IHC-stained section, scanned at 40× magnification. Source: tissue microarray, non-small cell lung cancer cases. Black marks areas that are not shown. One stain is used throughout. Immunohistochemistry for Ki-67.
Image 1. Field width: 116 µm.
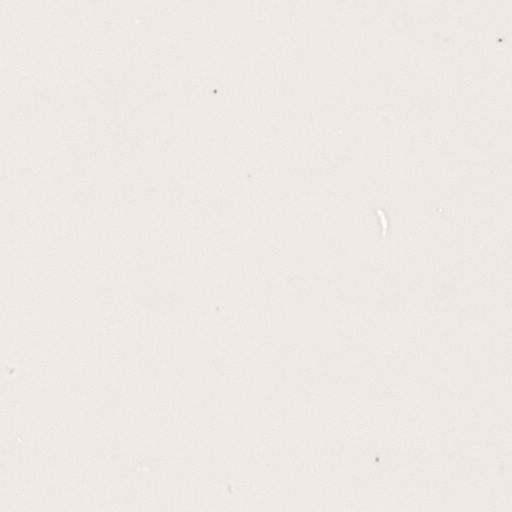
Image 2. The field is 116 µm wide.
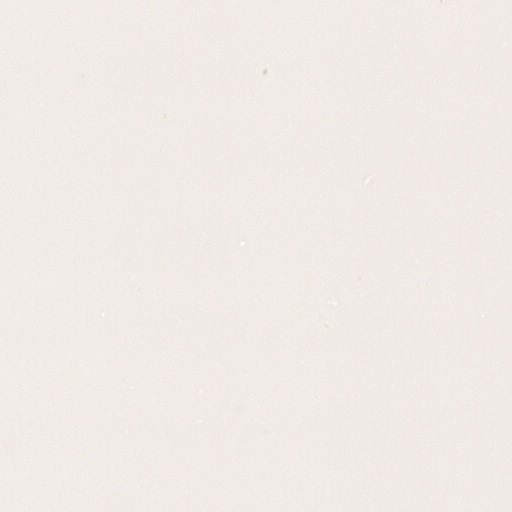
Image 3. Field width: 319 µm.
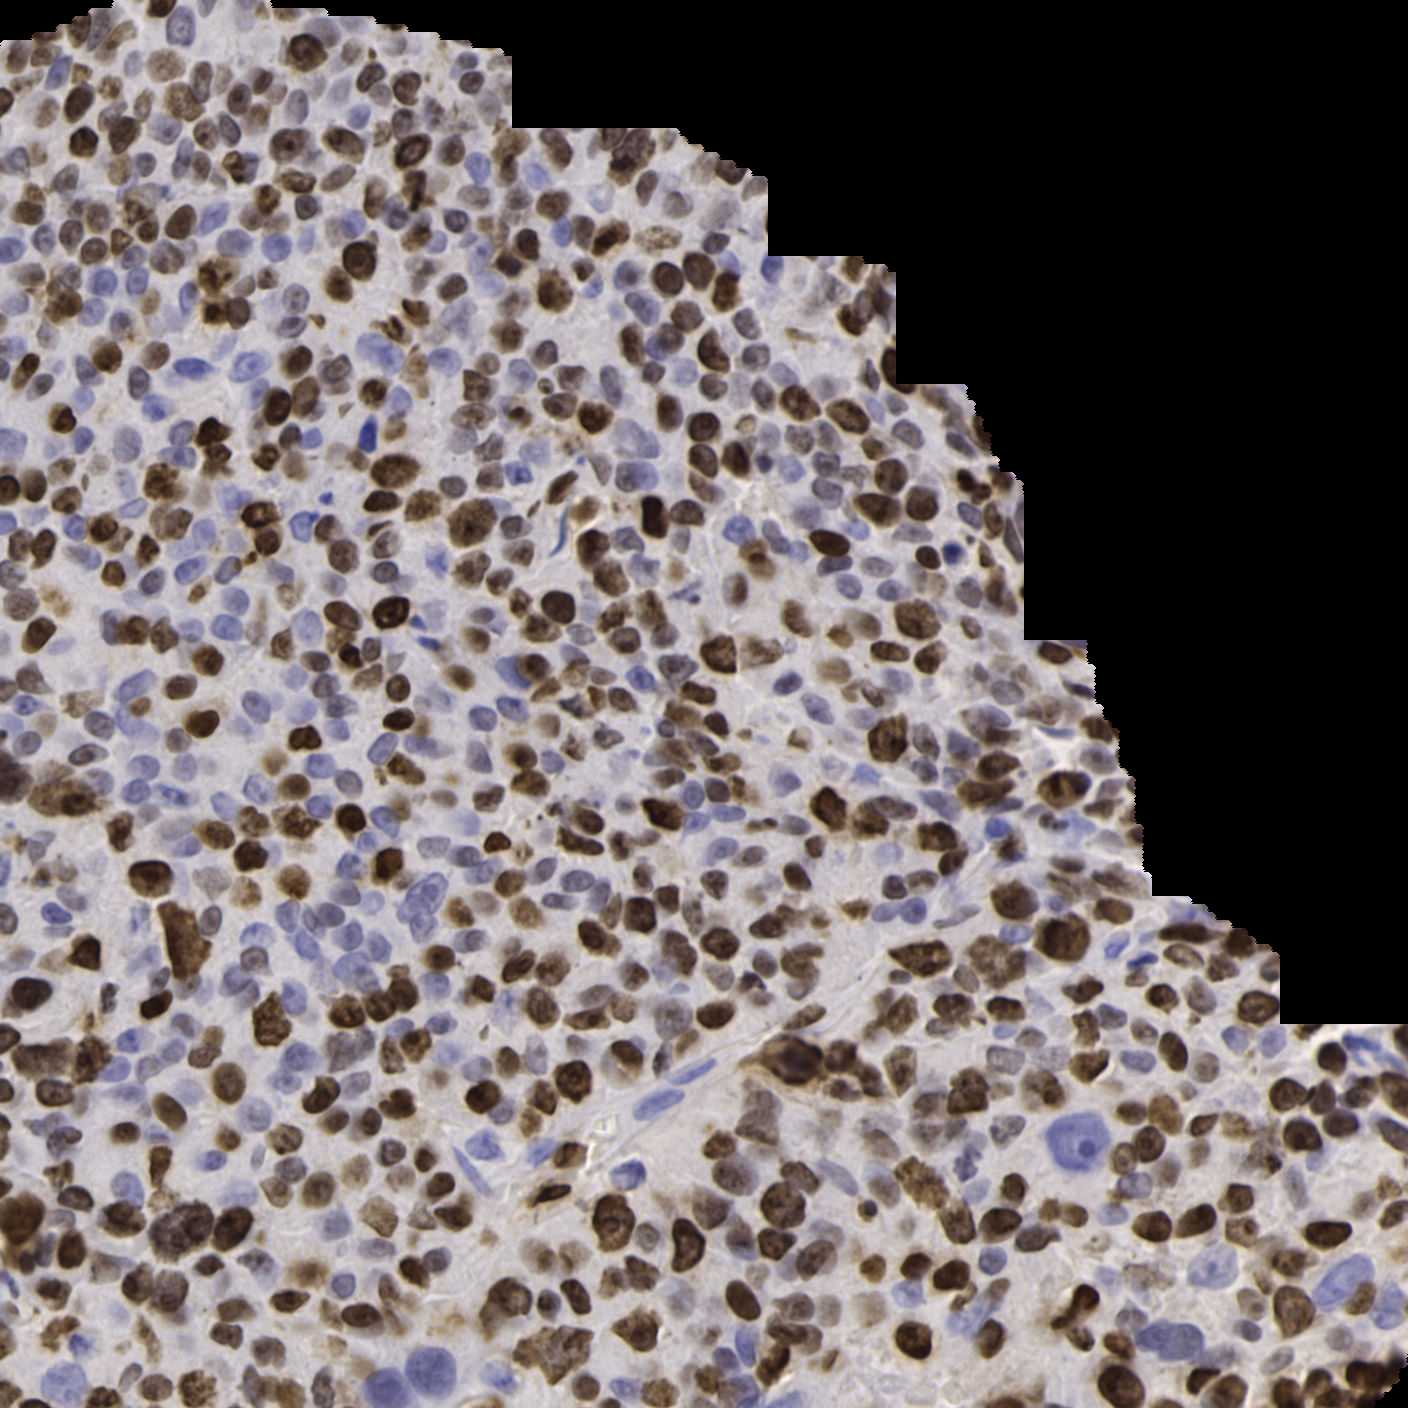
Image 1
{"tissue": "background"}
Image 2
{"tissue": "background"}
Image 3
{"tissue": "tumor"}